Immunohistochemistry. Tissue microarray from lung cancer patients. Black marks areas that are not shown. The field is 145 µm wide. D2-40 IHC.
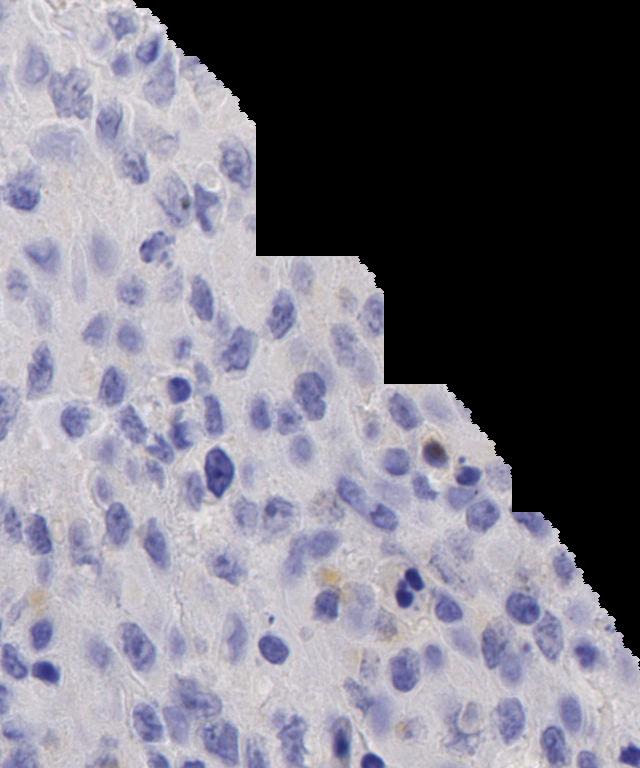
{"tissue": "tumor"}